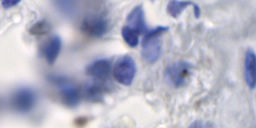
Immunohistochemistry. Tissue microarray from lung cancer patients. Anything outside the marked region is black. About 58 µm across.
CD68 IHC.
Tissue type: alveolar tissue.